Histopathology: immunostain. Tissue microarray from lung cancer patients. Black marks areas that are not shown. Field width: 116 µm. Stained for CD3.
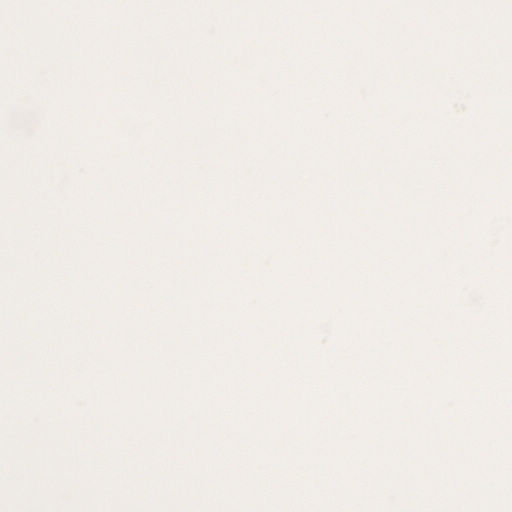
Background.